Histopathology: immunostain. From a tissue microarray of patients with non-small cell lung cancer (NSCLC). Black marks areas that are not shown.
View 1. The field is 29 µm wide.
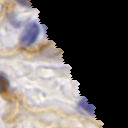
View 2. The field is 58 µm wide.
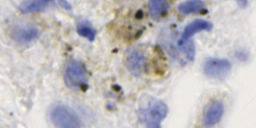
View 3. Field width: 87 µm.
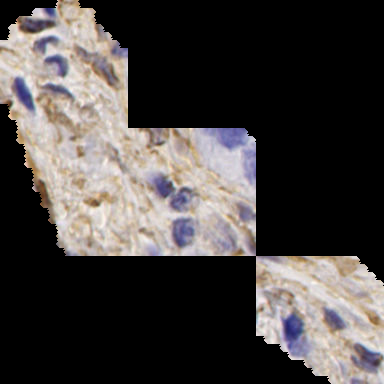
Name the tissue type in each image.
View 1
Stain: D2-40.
Alveoli.
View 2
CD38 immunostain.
Alveoli.
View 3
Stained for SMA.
Stroma.